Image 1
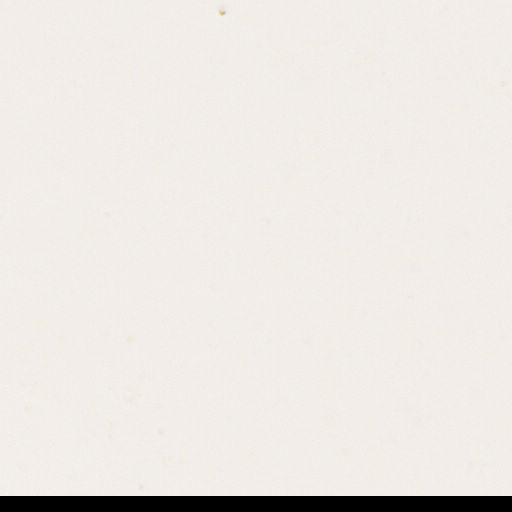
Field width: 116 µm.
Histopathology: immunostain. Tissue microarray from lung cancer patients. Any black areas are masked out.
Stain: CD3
Tissue: background
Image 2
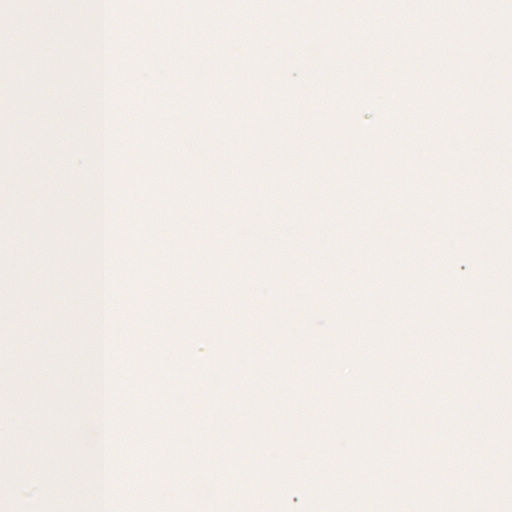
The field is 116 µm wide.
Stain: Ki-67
Tissue: background
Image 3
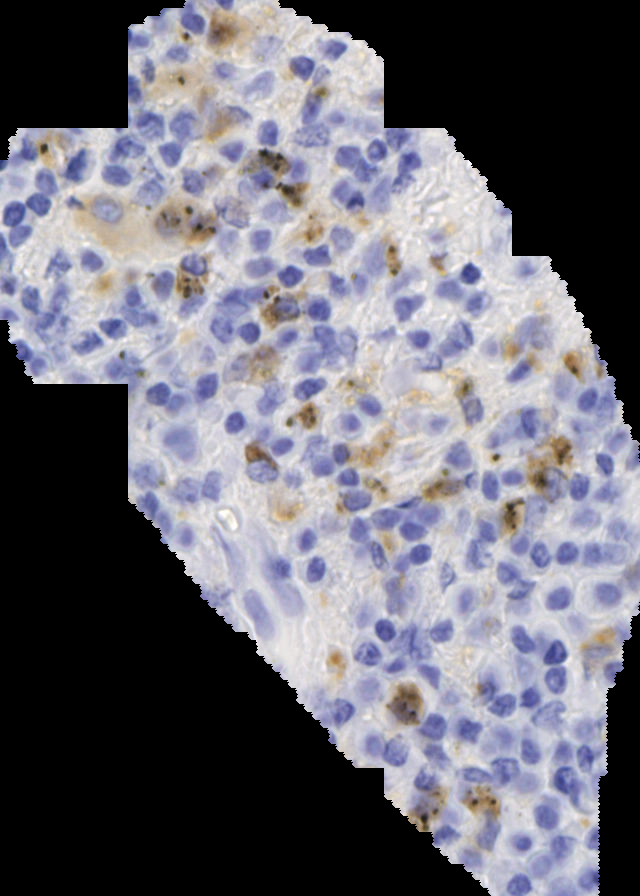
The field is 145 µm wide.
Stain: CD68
Tissue: immune cells